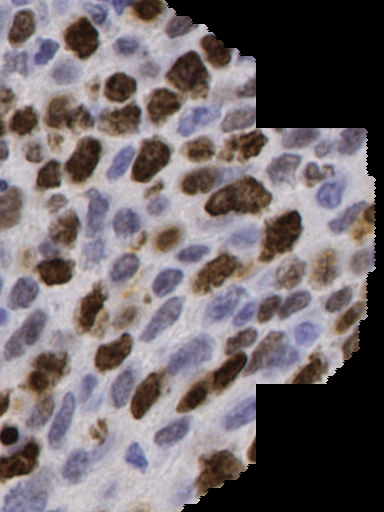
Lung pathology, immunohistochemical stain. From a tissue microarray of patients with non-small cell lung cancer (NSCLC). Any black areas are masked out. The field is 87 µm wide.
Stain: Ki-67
Tissue: tumor